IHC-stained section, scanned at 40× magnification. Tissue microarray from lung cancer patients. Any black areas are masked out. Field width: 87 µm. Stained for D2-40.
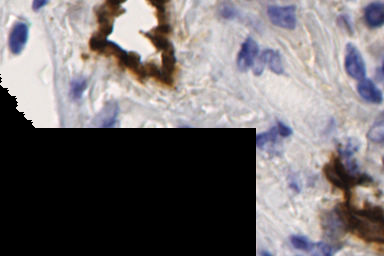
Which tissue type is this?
Alveoli.